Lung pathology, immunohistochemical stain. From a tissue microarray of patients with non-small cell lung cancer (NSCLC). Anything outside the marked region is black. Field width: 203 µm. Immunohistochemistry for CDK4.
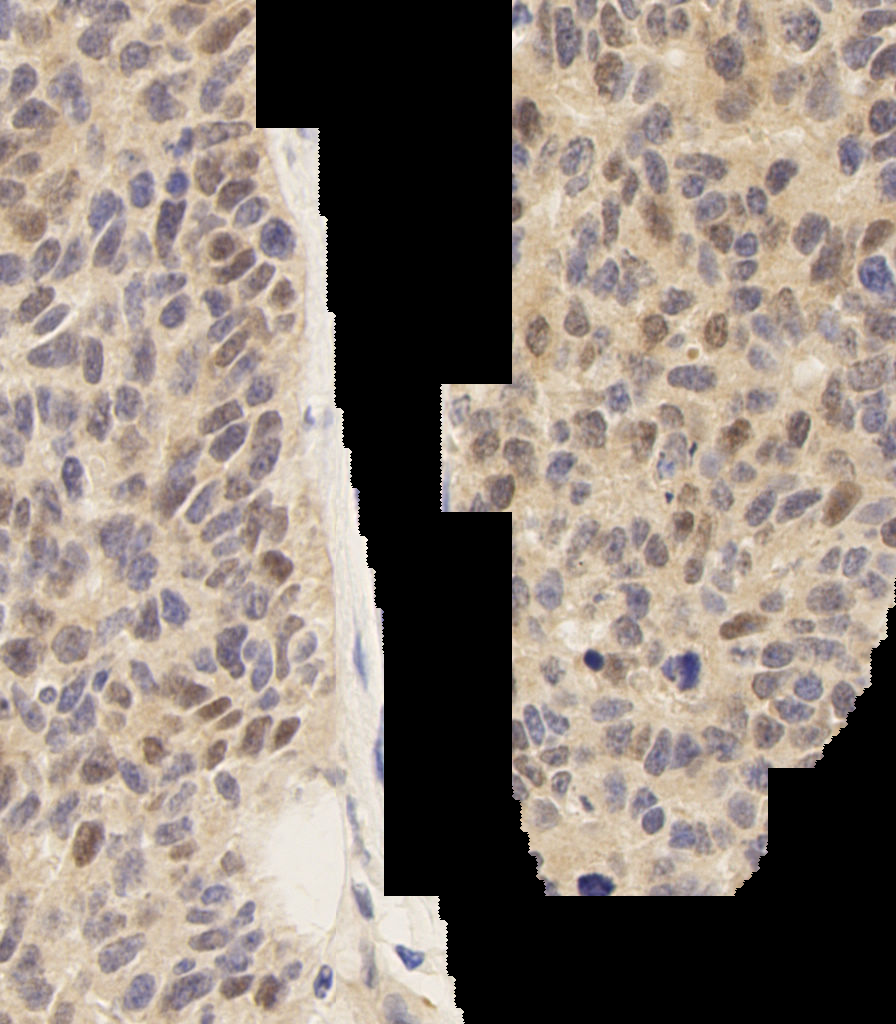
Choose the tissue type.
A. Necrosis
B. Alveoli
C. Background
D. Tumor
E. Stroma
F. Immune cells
D. Tumor